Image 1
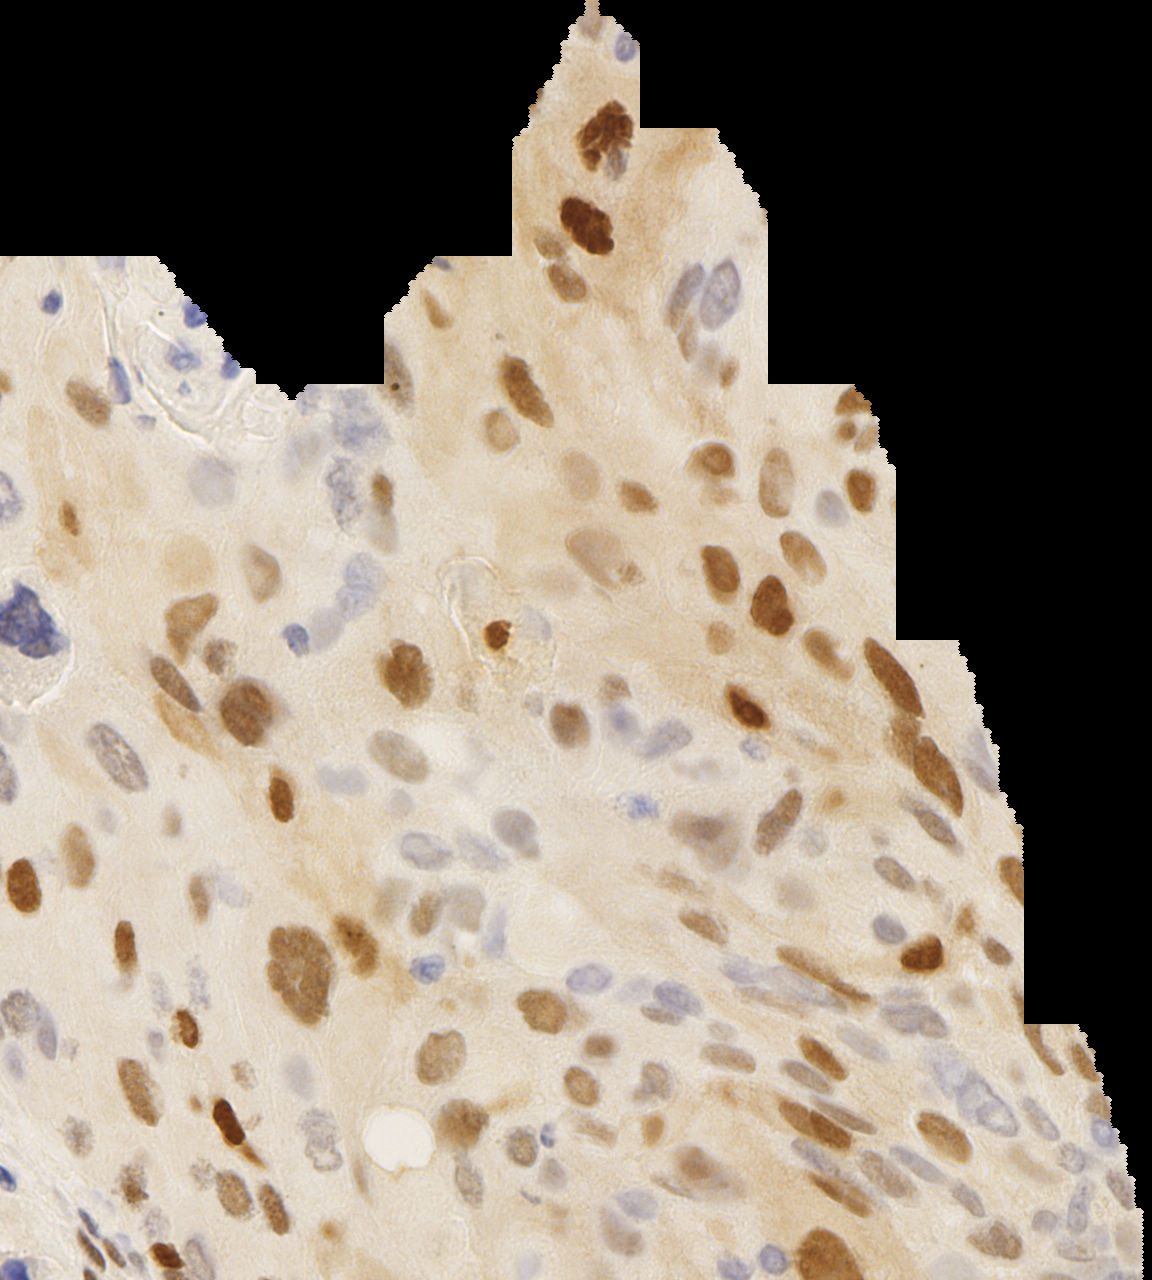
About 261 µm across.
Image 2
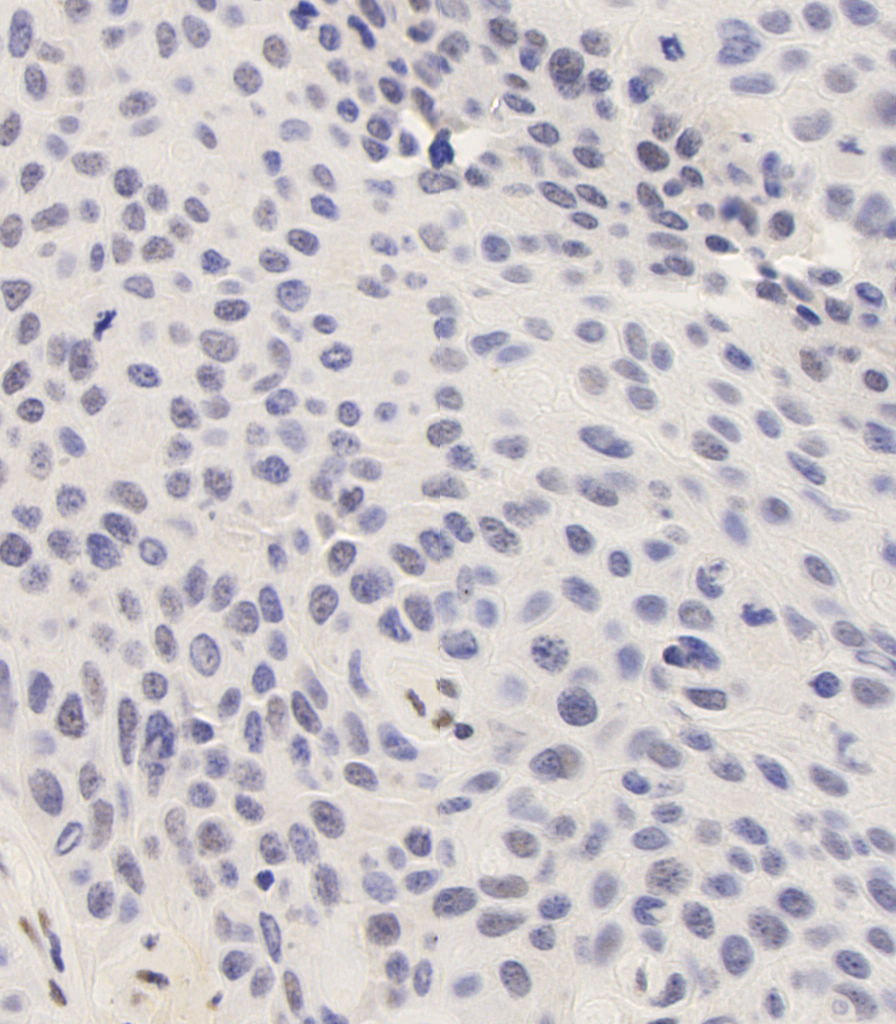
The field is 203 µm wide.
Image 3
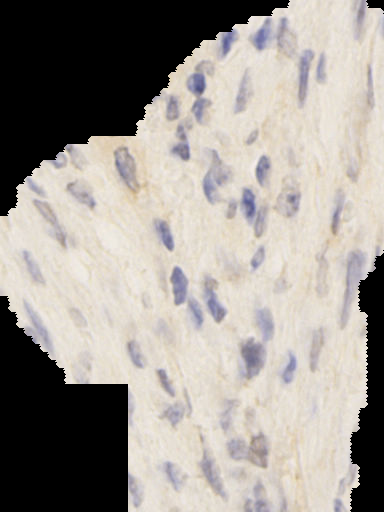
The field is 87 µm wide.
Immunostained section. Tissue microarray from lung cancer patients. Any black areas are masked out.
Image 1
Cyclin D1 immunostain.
The region was marked as tumor.
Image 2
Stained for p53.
Tissue type: tumor.
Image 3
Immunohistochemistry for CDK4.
Predominantly stromal tissue.